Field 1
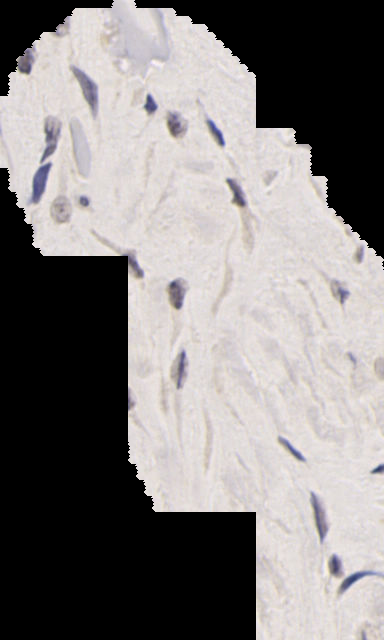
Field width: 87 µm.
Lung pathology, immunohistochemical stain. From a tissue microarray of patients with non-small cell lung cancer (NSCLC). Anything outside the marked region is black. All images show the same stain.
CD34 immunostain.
Predominantly stromal tissue.
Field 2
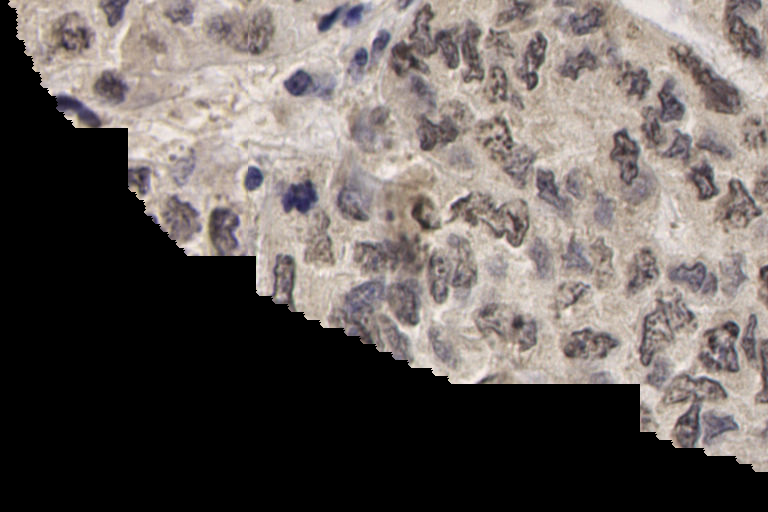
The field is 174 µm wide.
This field shows tumor.
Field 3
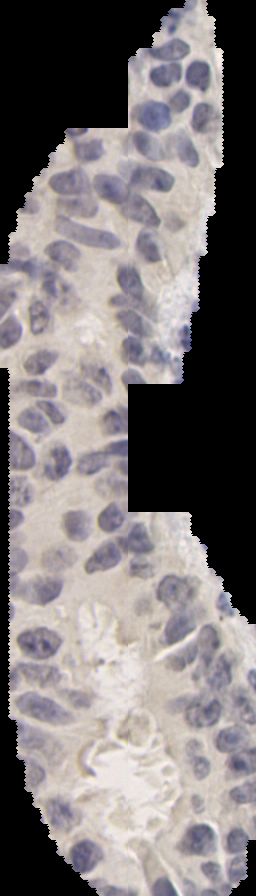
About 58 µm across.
The field consists mainly of tumor.
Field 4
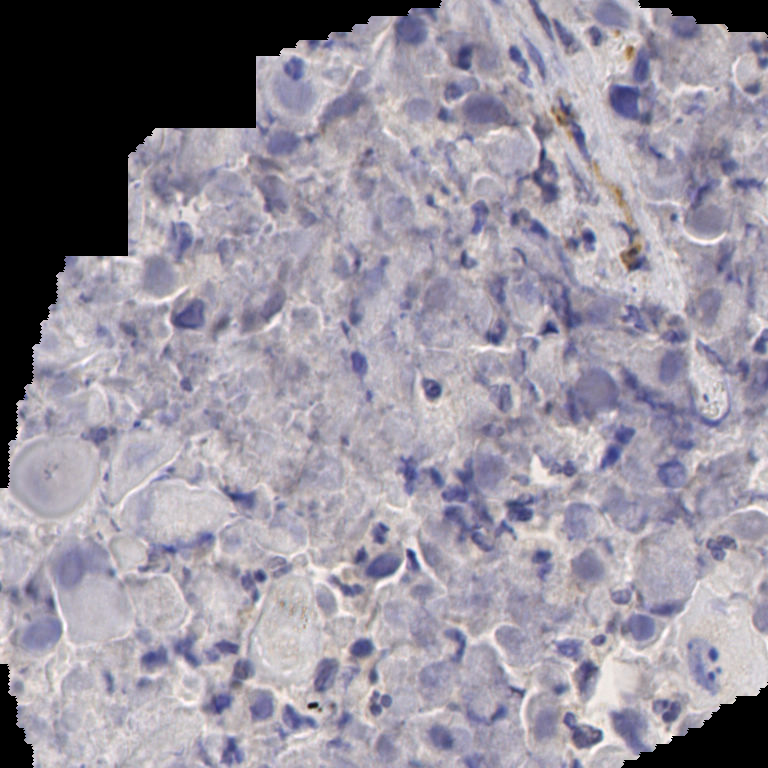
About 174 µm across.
The field consists mainly of necrotic tissue.